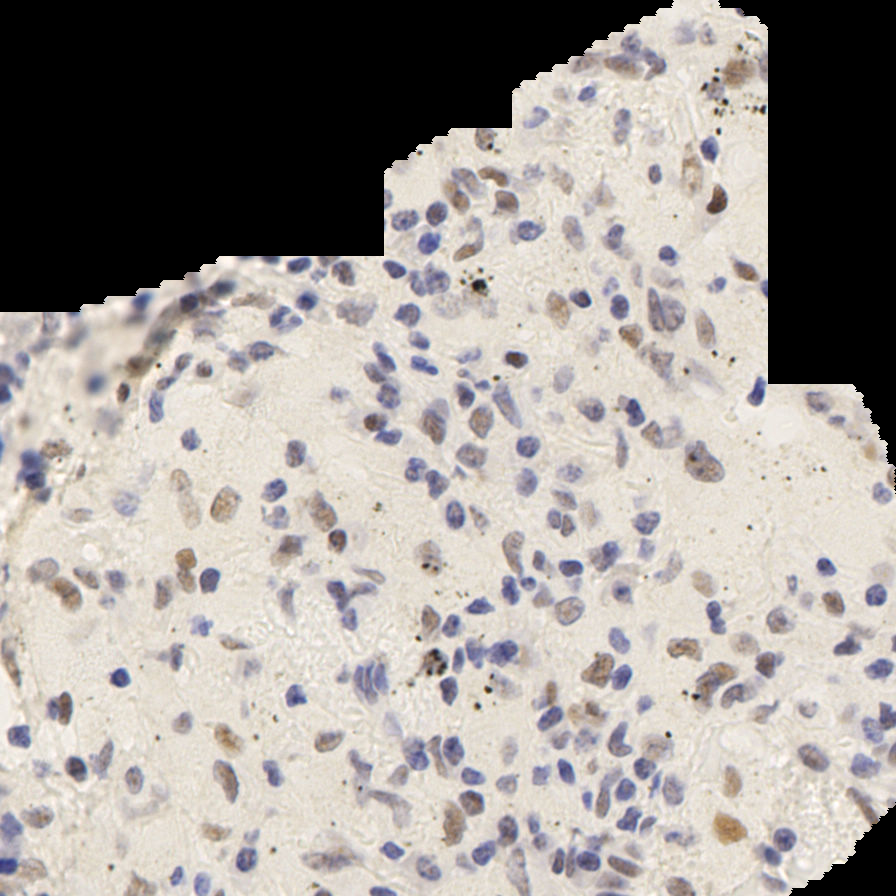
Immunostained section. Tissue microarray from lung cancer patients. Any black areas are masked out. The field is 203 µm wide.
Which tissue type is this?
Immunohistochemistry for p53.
Stroma.